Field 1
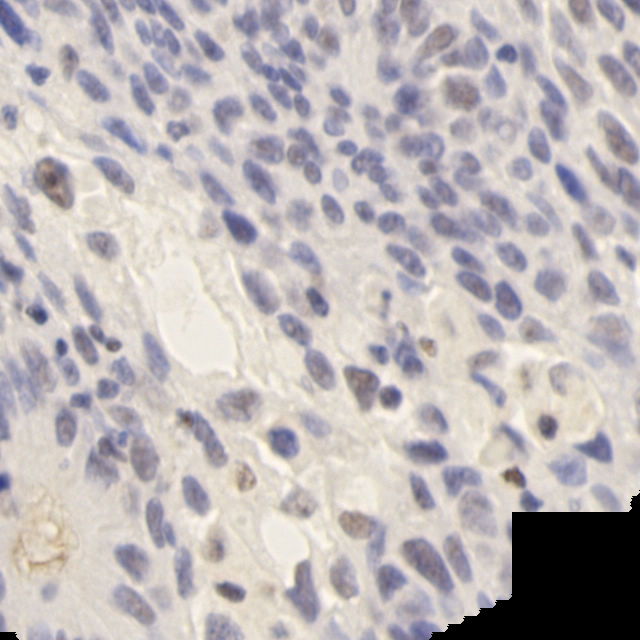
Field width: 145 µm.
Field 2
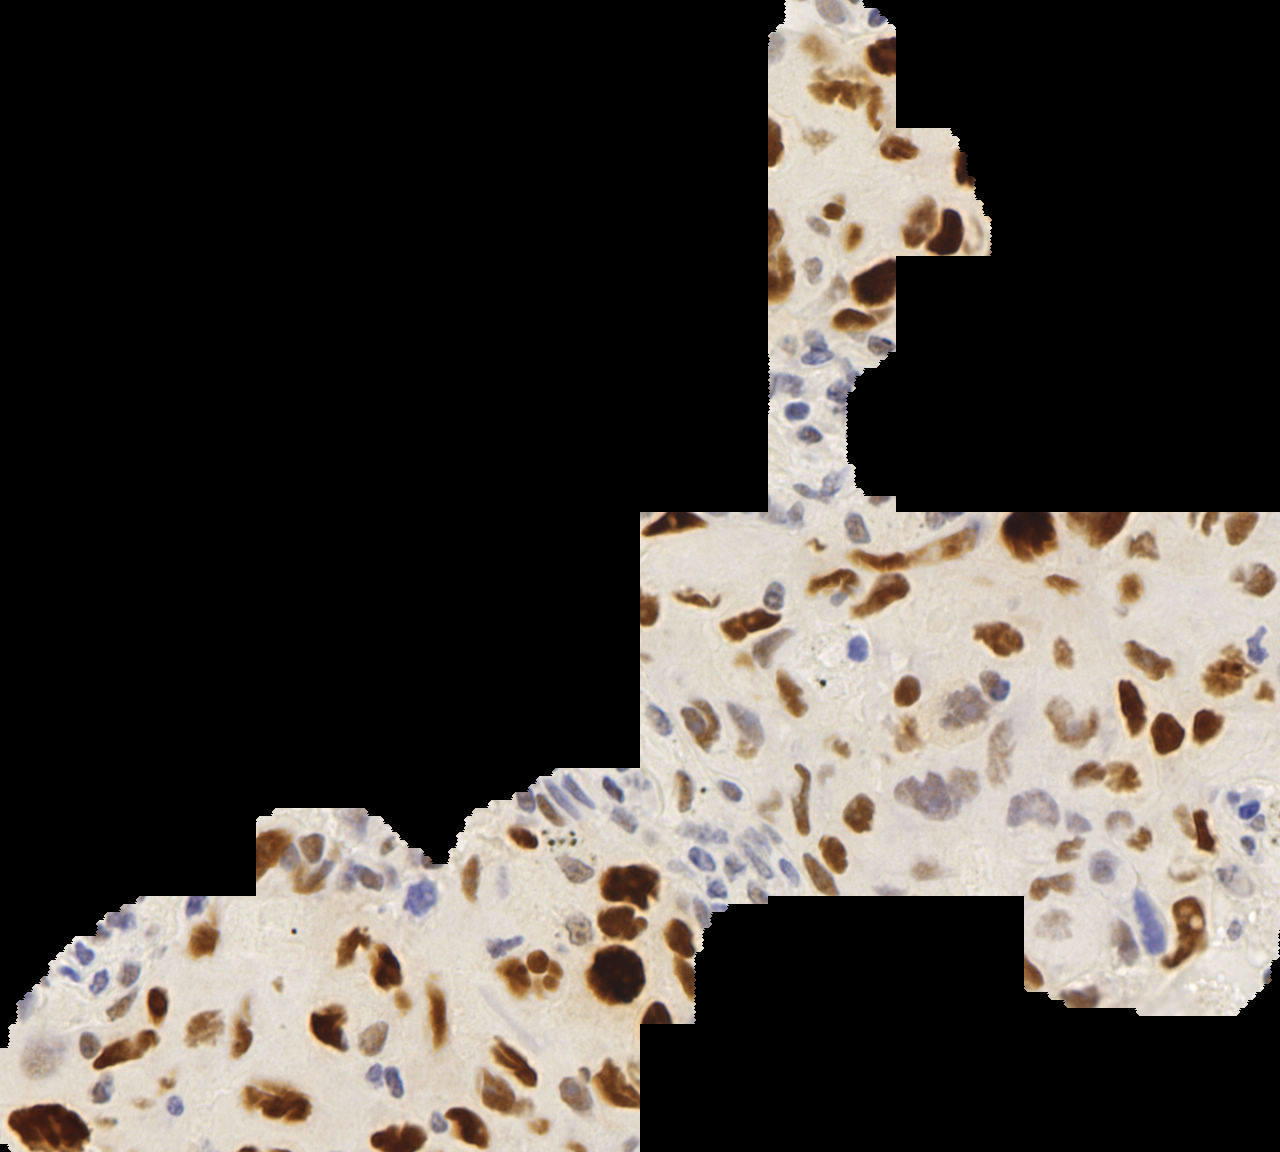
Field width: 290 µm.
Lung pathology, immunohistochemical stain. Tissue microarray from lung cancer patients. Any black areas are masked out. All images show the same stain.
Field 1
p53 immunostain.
The field consists mainly of tumor cells.
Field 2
The field consists mainly of tumor cells.